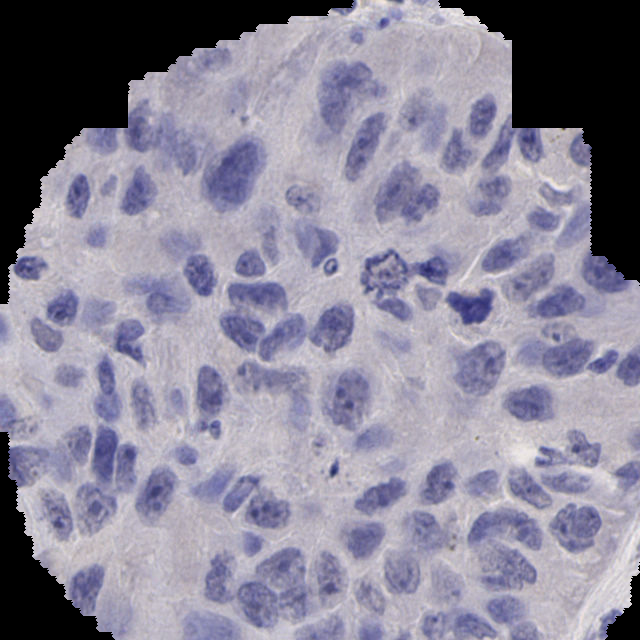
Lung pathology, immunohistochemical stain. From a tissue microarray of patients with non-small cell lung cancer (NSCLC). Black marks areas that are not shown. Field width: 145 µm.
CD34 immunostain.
Predominantly tumor tissue.